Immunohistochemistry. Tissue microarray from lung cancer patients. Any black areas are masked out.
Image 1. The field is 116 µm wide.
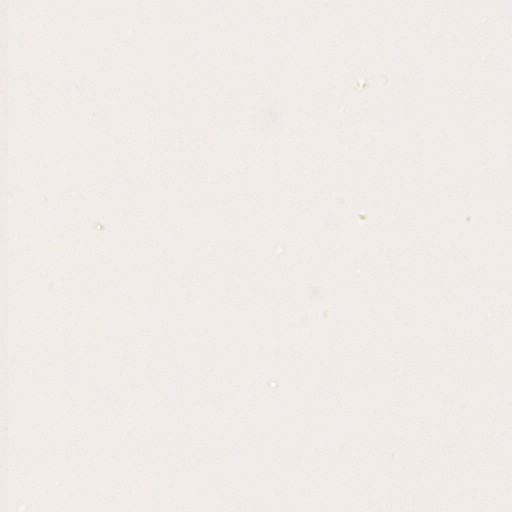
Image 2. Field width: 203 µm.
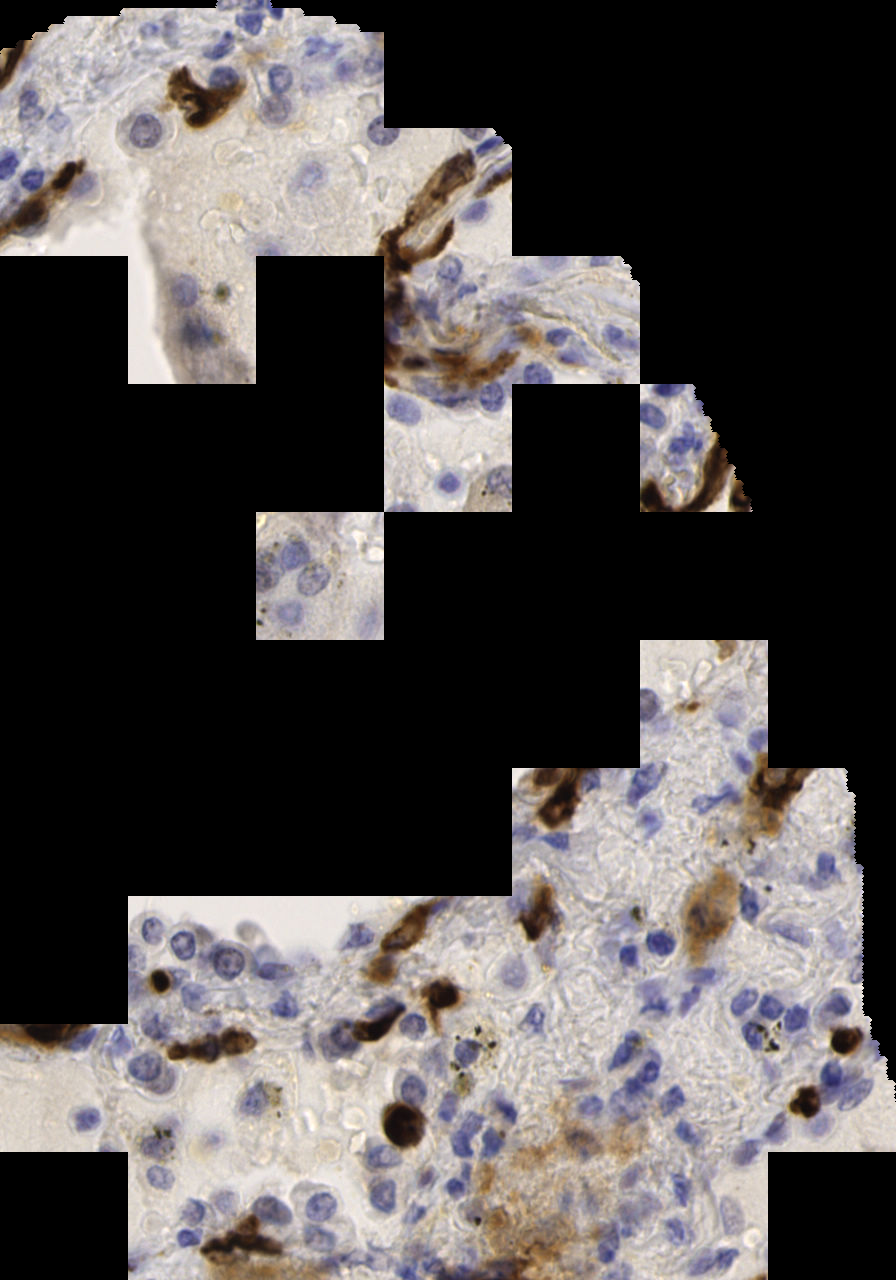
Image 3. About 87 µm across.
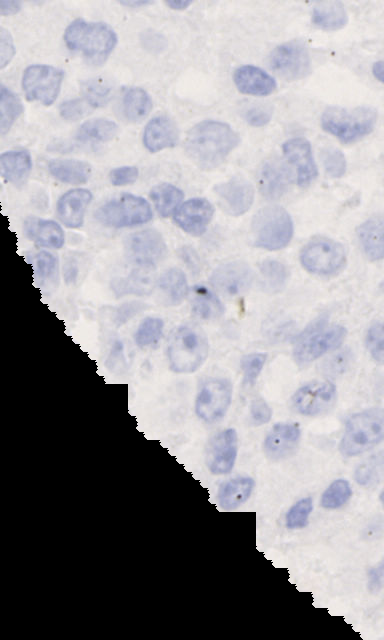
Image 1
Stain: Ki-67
Tissue: background
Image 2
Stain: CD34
Tissue: alveoli
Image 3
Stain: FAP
Tissue: tumor